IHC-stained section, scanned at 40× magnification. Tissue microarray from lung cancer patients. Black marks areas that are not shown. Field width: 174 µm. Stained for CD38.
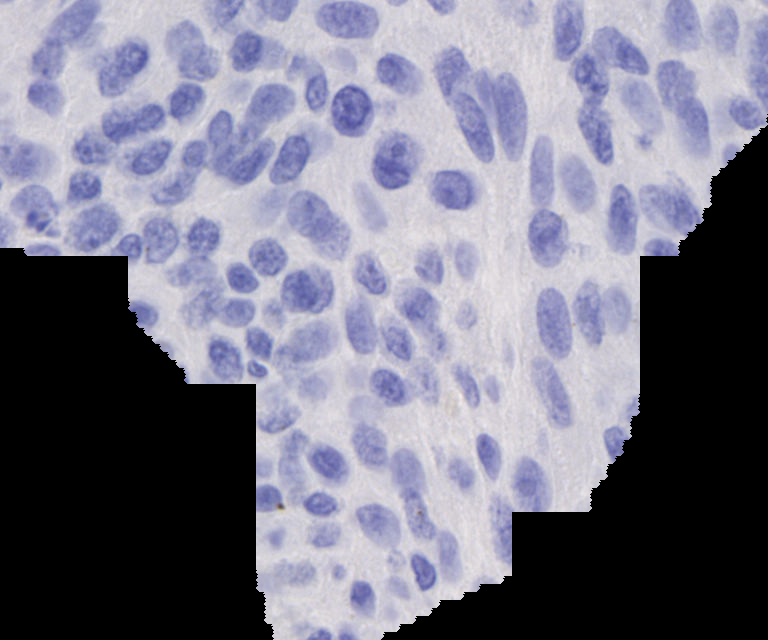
Tissue: tumor